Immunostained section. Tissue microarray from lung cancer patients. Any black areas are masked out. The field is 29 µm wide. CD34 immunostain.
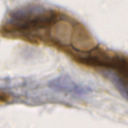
Predominantly alveolar tissue.